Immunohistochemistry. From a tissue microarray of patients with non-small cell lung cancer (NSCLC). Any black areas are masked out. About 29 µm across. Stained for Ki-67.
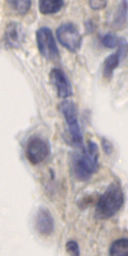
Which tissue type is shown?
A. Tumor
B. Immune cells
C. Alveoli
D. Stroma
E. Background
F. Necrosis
C. Alveoli